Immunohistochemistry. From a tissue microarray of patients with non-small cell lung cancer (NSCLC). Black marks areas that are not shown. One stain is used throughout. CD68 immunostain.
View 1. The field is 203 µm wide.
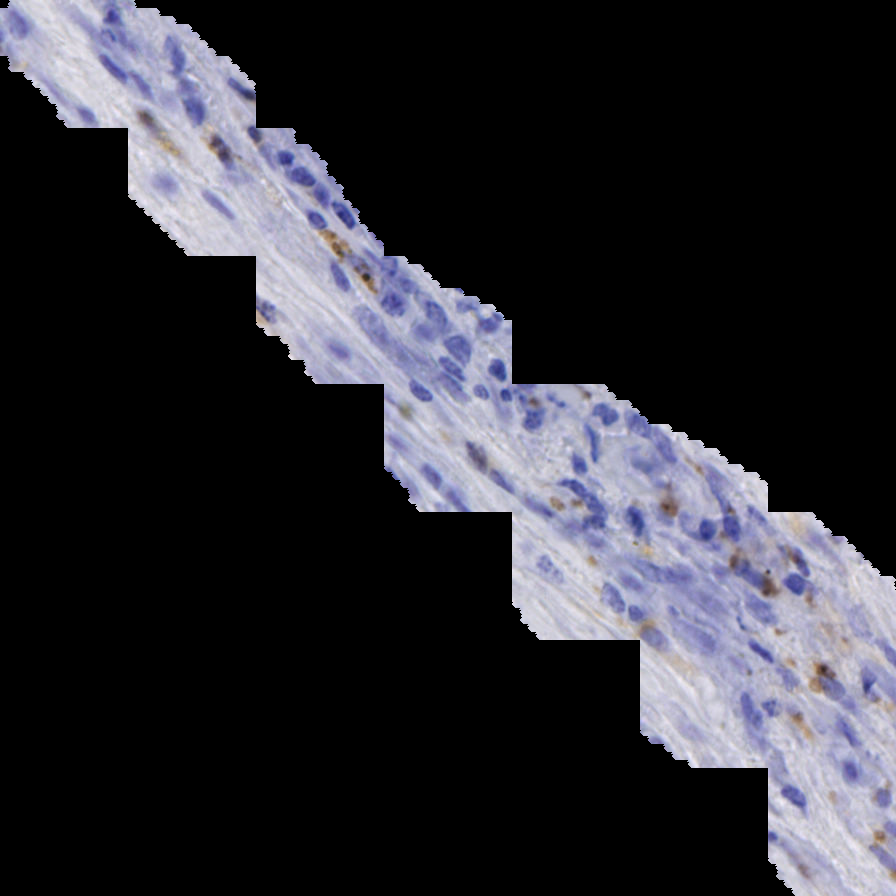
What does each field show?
Stroma.
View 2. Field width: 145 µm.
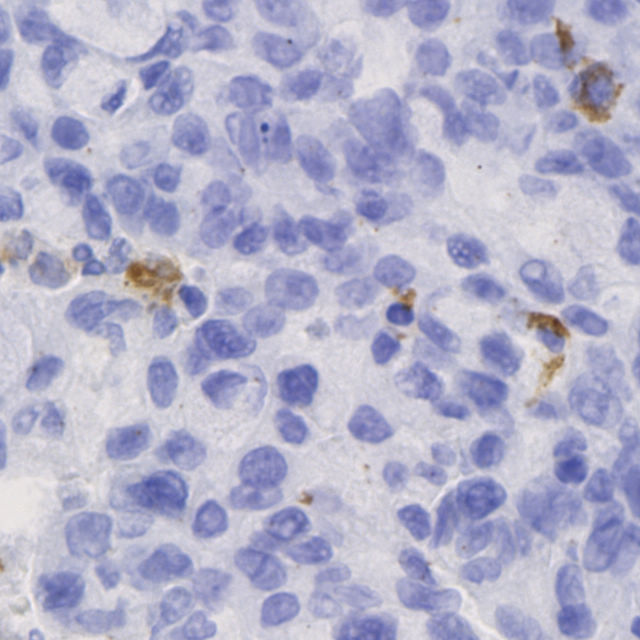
Tumor.